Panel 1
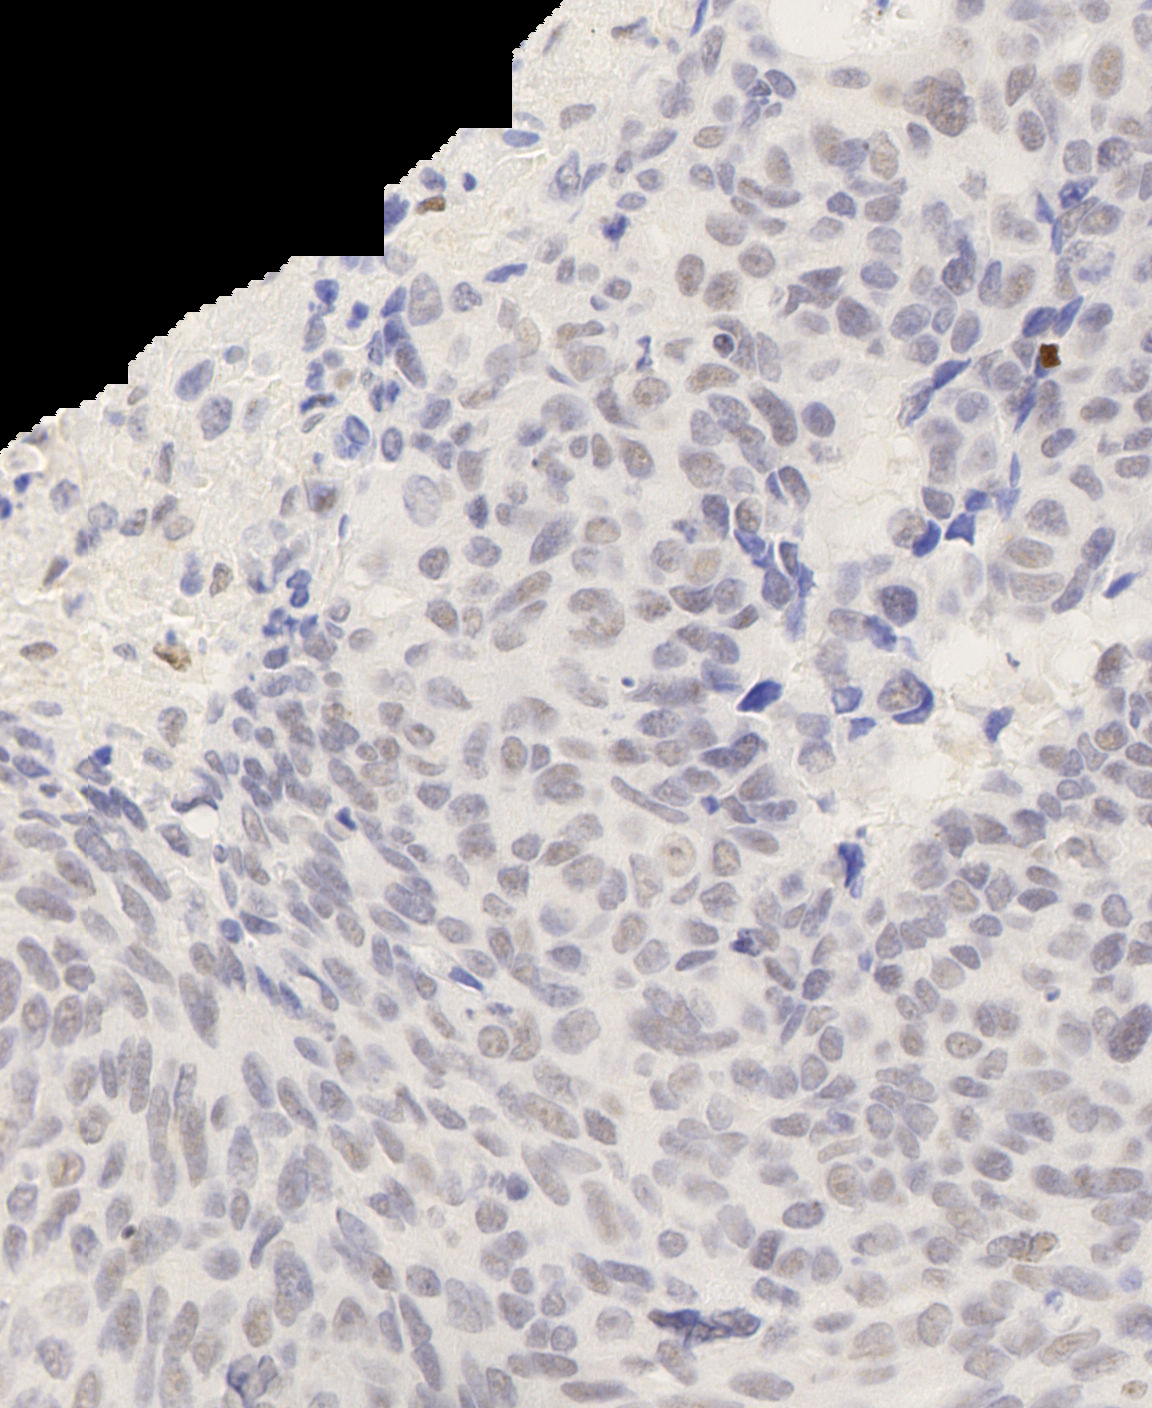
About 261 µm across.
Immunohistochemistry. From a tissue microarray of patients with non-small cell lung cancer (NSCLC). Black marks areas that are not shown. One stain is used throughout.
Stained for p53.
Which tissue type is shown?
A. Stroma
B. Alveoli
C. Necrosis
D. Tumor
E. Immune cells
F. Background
D. Tumor
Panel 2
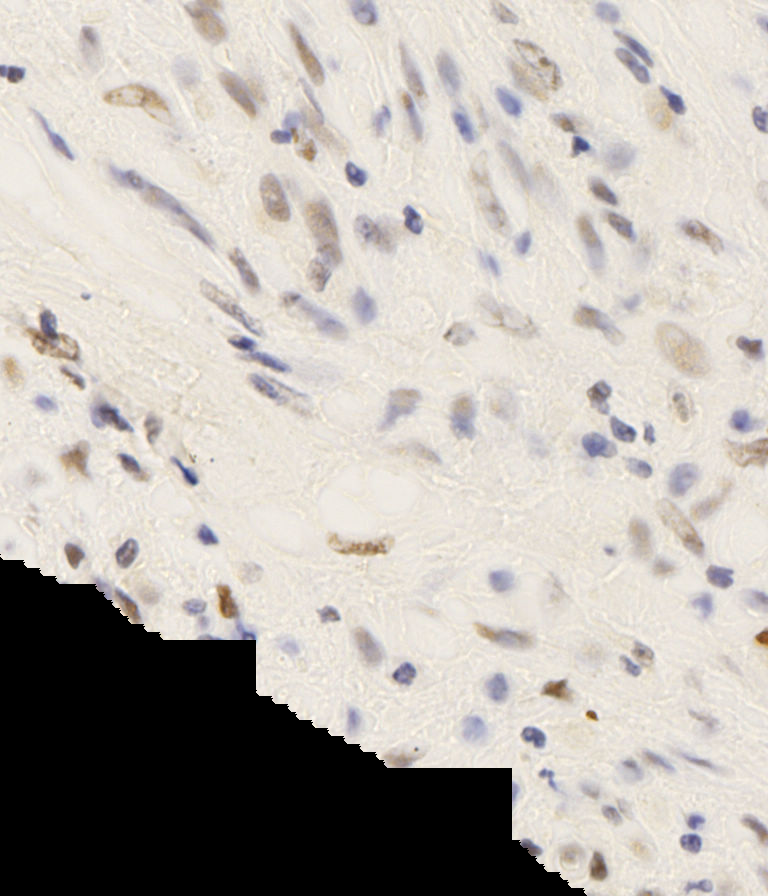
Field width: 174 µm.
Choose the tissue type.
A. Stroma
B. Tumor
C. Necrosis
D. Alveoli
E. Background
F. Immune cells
A. Stroma